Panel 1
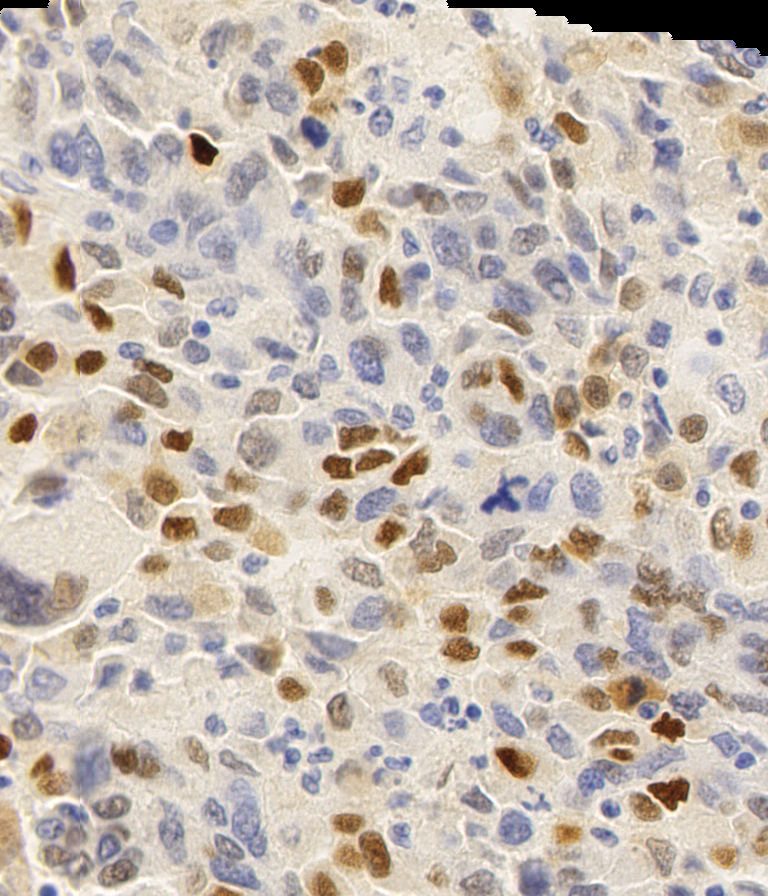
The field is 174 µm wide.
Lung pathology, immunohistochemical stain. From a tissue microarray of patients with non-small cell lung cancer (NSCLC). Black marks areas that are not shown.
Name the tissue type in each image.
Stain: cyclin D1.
Tumor.
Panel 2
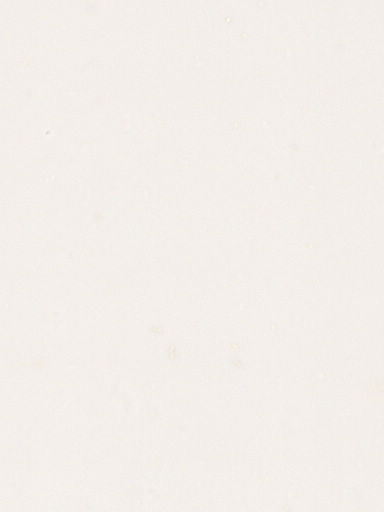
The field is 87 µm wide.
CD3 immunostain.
Background.
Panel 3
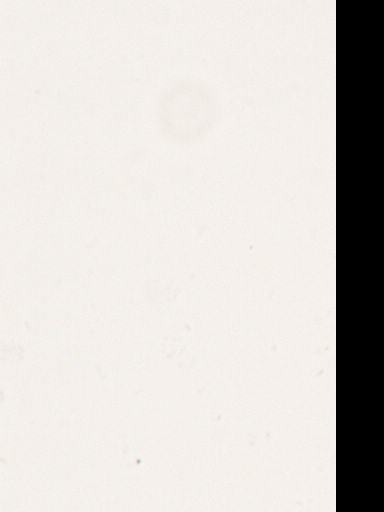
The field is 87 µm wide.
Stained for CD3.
Background.
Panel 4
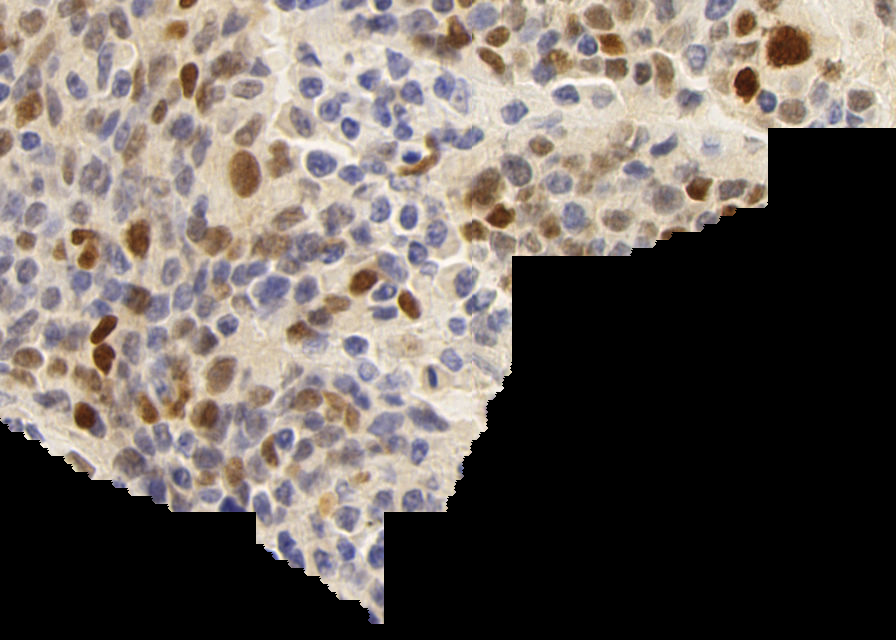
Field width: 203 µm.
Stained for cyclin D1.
Tumor.